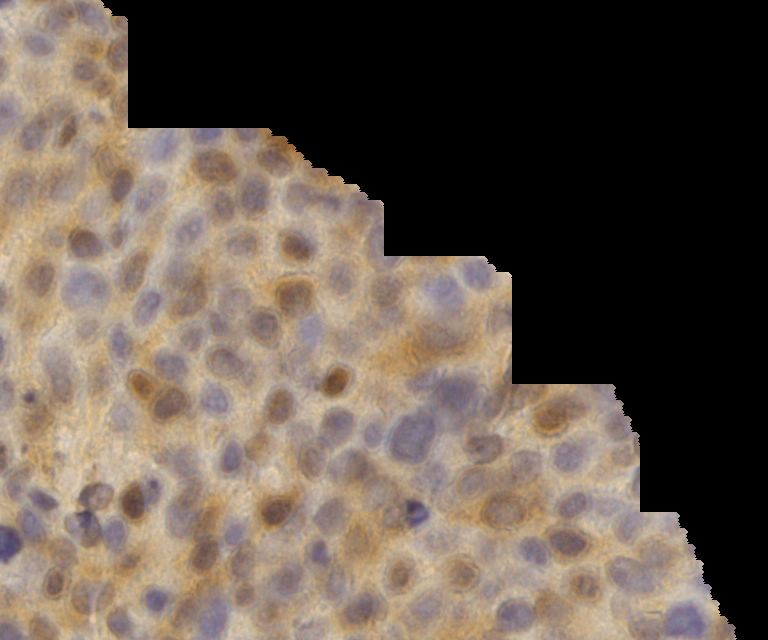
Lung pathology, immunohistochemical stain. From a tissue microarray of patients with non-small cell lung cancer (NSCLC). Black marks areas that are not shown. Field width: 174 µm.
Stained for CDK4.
Predominantly tumor tissue.